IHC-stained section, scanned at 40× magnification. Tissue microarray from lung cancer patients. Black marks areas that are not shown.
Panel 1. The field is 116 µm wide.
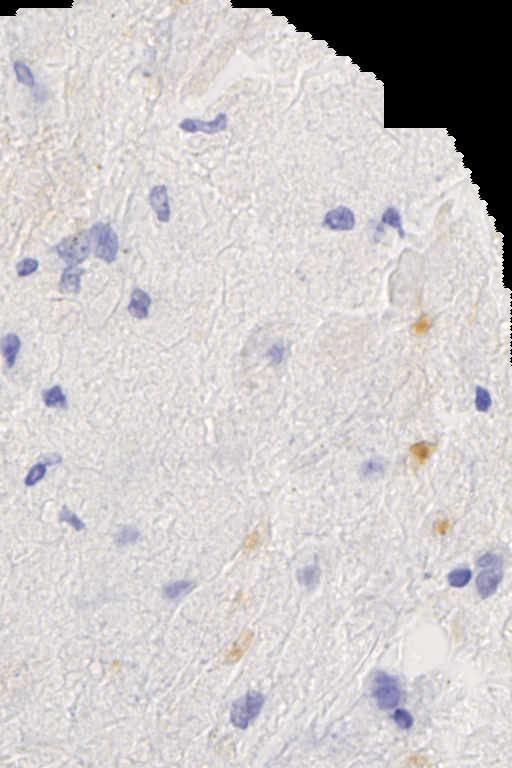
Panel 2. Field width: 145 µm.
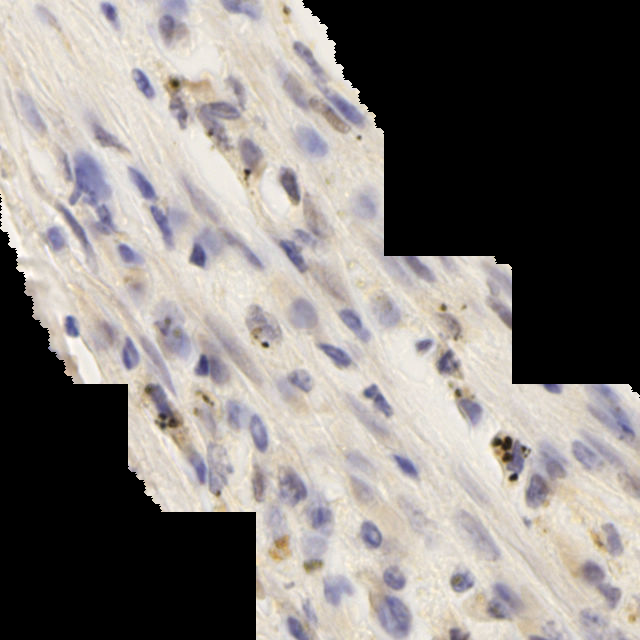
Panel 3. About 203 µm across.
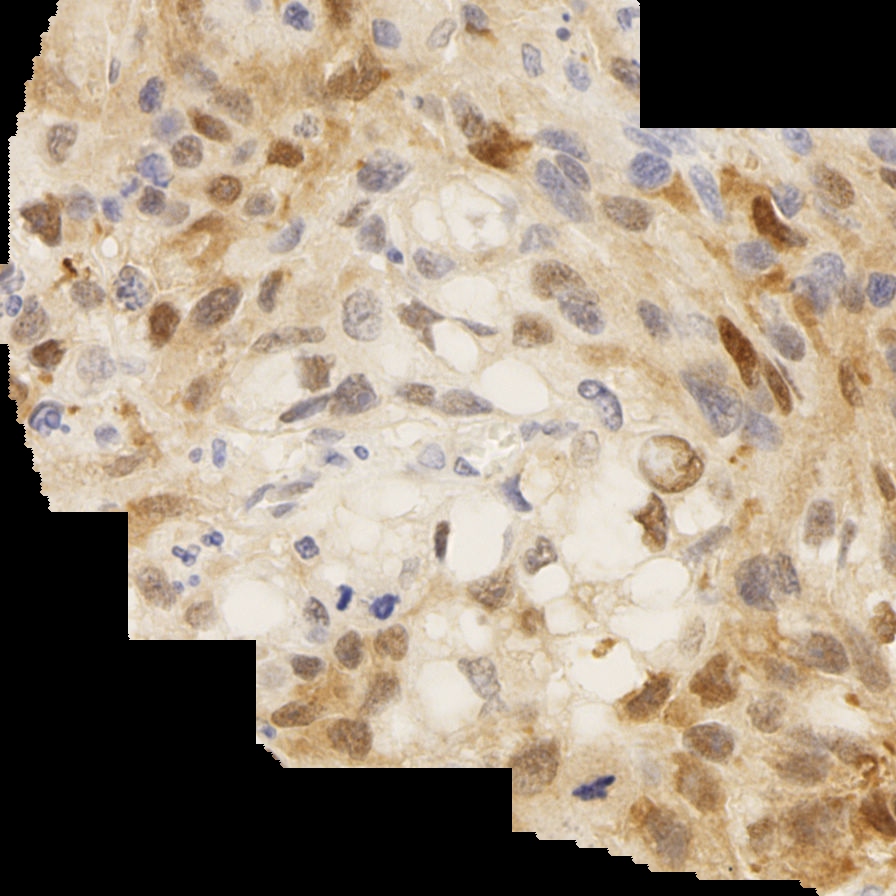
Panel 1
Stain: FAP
Tissue: necrosis
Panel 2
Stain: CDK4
Tissue: stroma
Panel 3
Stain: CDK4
Tissue: tumor